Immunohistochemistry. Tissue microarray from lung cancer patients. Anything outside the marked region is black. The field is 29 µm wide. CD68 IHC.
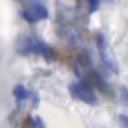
Tissue type: alveoli.